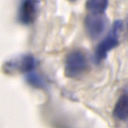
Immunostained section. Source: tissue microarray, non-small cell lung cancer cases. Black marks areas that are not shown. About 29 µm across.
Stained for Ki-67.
This field shows alveolar tissue.